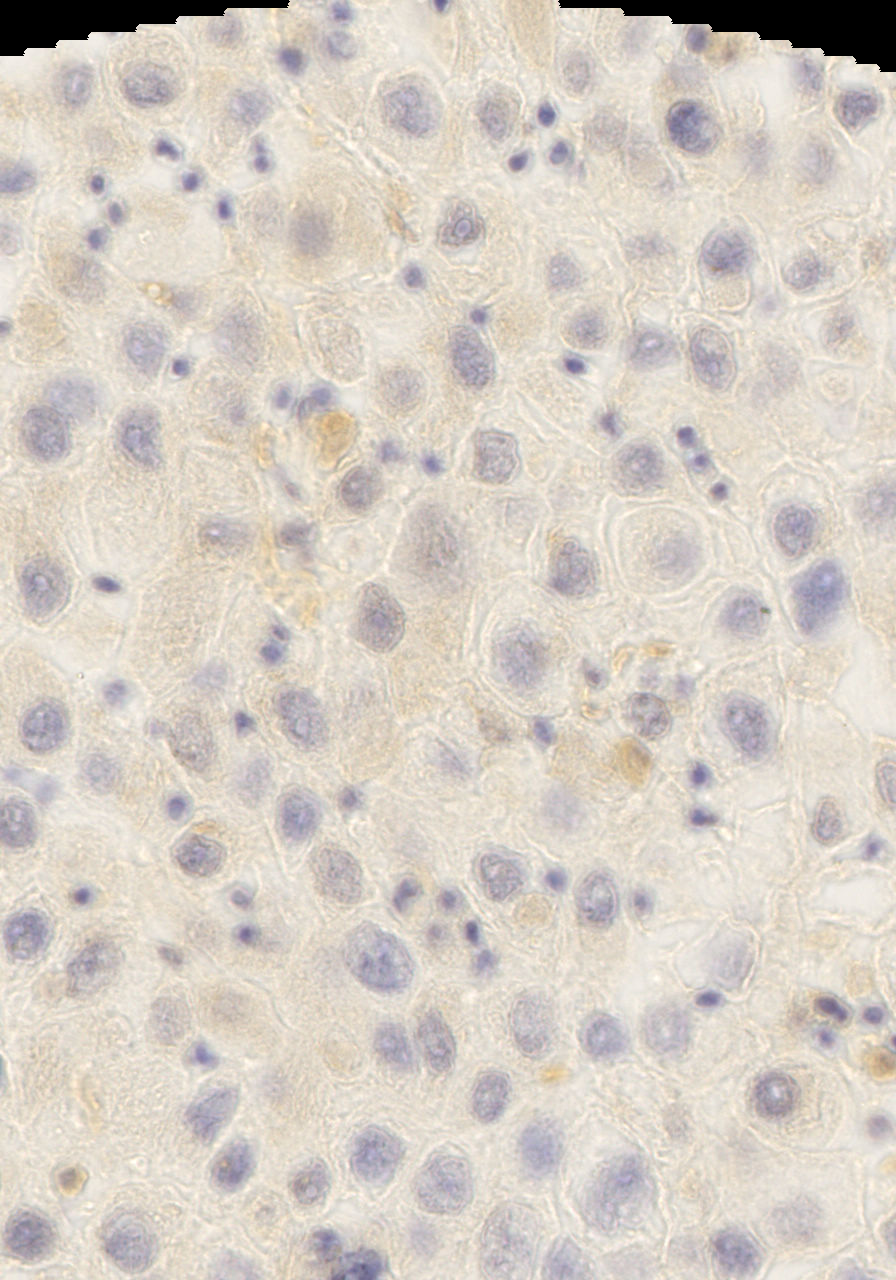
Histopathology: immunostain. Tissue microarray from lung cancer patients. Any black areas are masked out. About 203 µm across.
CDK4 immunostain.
The region was marked as tumor cells.